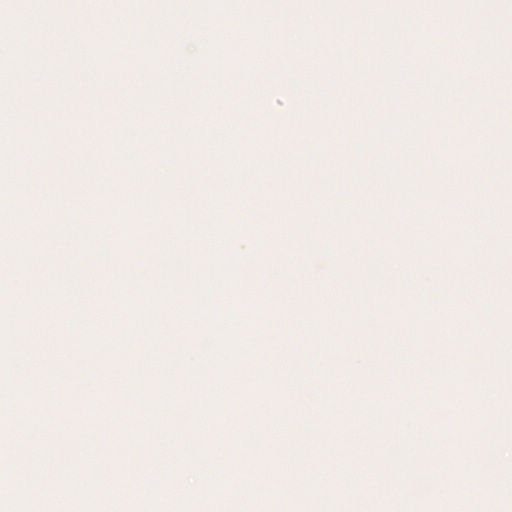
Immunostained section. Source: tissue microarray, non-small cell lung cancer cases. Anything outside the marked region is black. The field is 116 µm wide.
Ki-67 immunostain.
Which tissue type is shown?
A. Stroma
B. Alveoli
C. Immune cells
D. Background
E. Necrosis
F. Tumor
D. Background